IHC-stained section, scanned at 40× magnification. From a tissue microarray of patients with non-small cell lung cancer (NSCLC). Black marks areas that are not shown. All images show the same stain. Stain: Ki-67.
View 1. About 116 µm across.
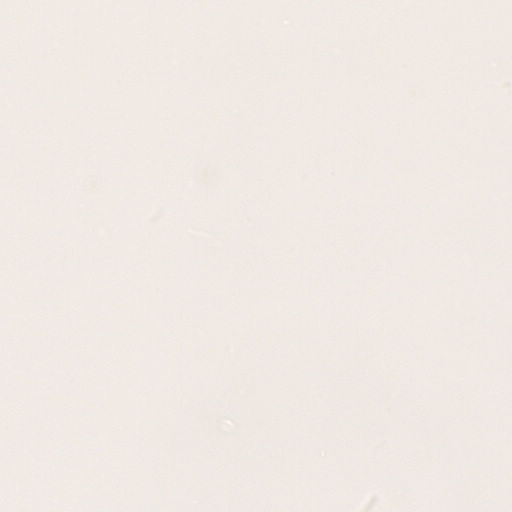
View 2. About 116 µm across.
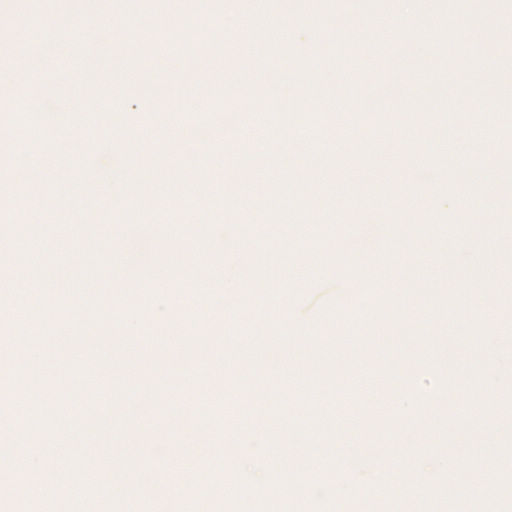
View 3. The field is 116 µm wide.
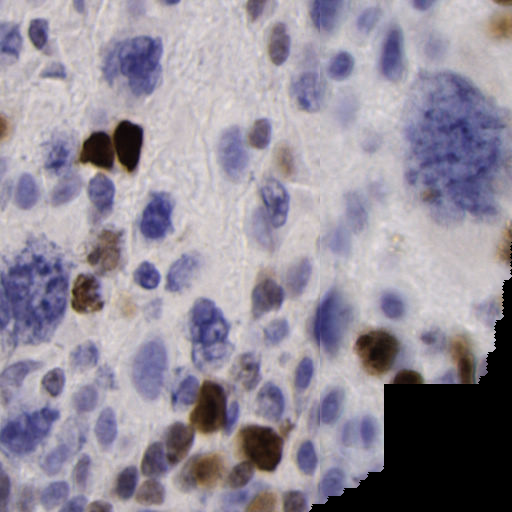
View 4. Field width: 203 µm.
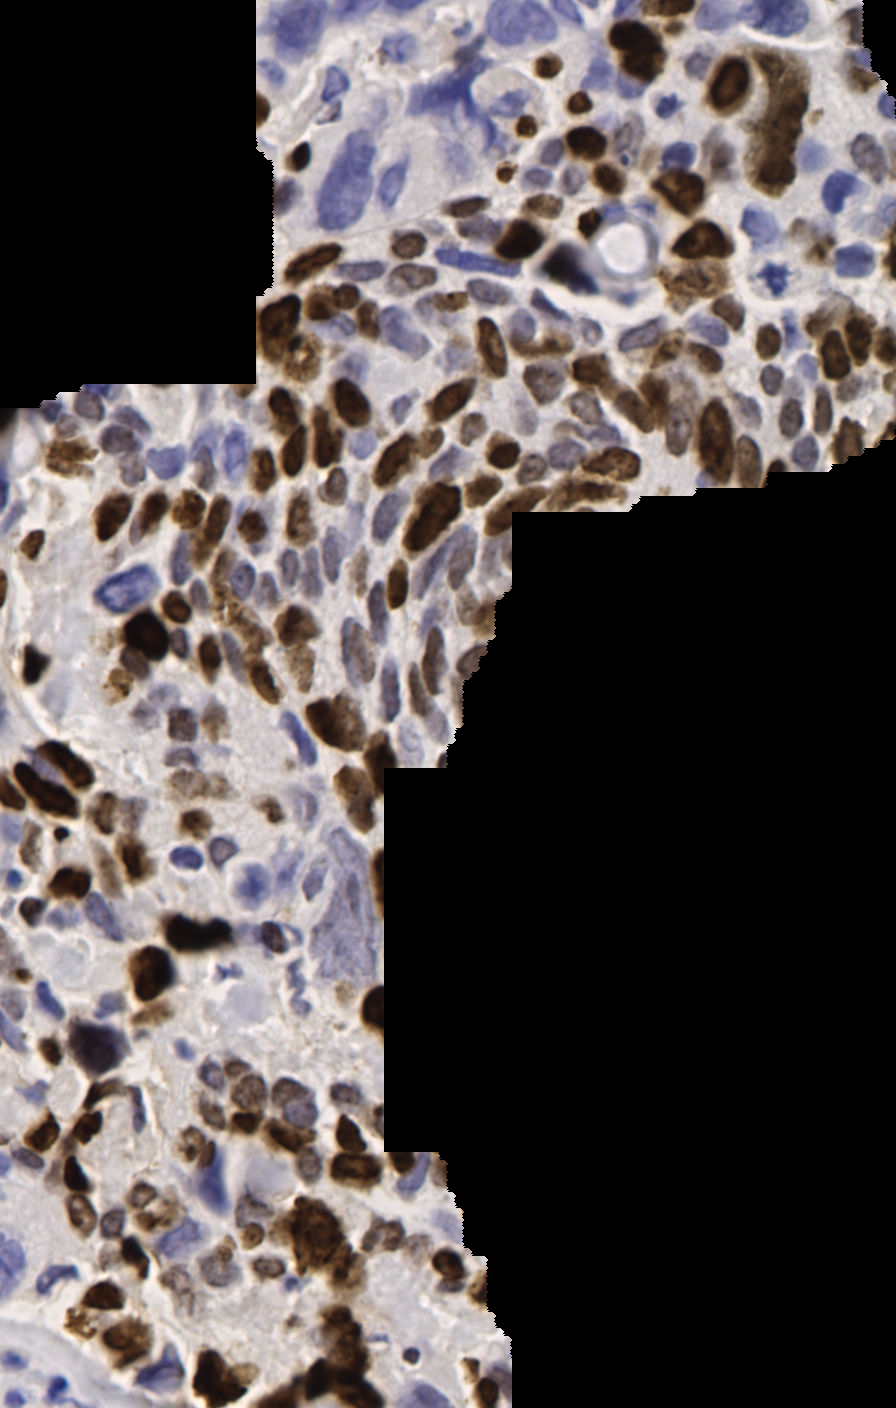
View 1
Tissue: background
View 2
Tissue: background
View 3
Tissue: tumor
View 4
Tissue: tumor